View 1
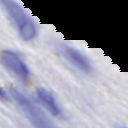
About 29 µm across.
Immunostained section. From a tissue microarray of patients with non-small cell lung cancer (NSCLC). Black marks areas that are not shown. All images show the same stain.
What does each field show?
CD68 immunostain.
Stromal tissue.
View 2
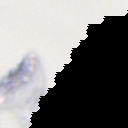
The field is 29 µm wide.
Alveoli.
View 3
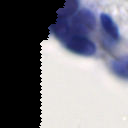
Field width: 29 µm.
Alveoli.